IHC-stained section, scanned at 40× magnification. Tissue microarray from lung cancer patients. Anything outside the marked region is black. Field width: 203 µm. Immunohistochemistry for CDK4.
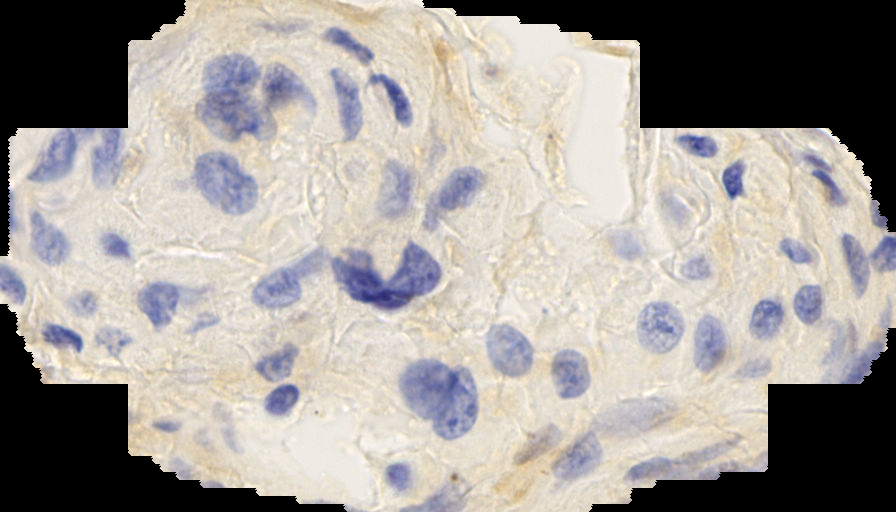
Tissue: tumor